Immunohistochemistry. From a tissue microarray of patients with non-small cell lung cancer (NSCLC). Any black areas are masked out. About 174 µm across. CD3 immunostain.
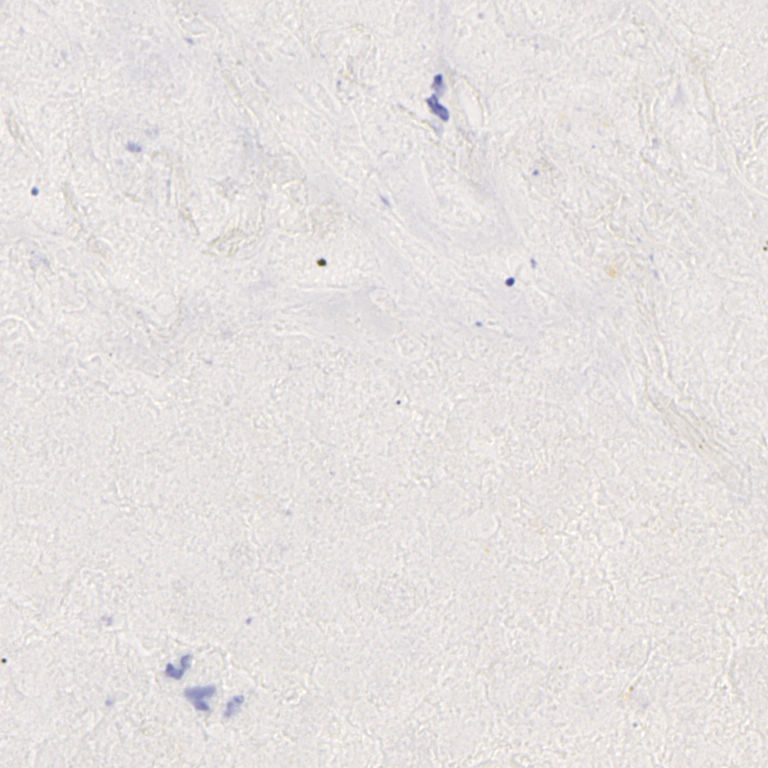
This field shows necrosis.